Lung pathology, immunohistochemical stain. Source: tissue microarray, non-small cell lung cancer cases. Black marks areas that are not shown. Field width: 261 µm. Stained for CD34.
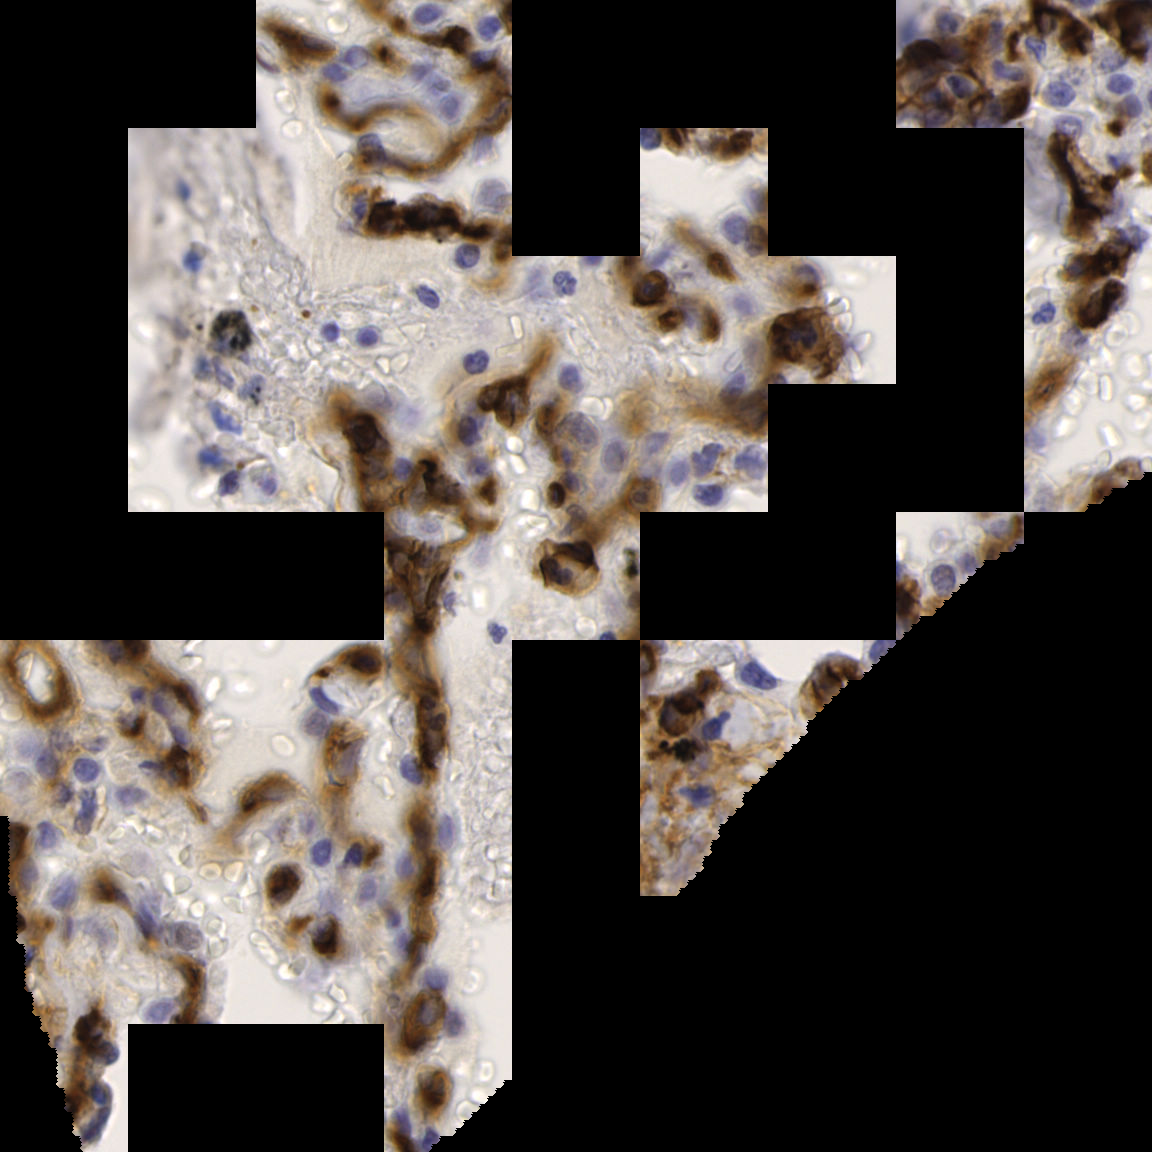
Tissue: alveoli